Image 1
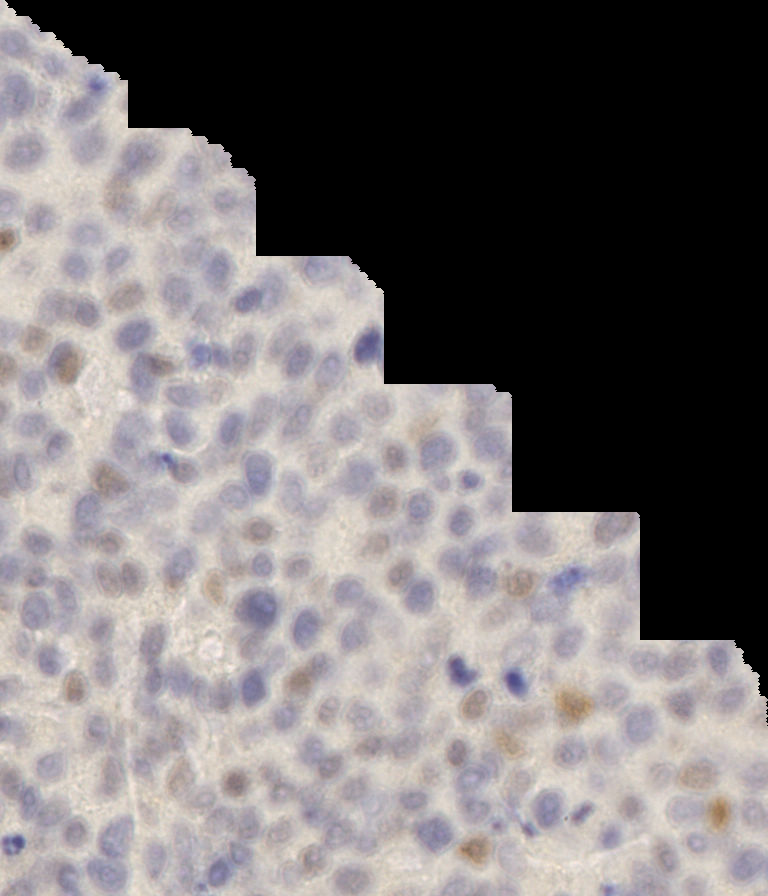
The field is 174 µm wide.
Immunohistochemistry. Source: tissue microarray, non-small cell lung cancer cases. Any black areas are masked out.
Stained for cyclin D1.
Tissue type: tumor tissue.
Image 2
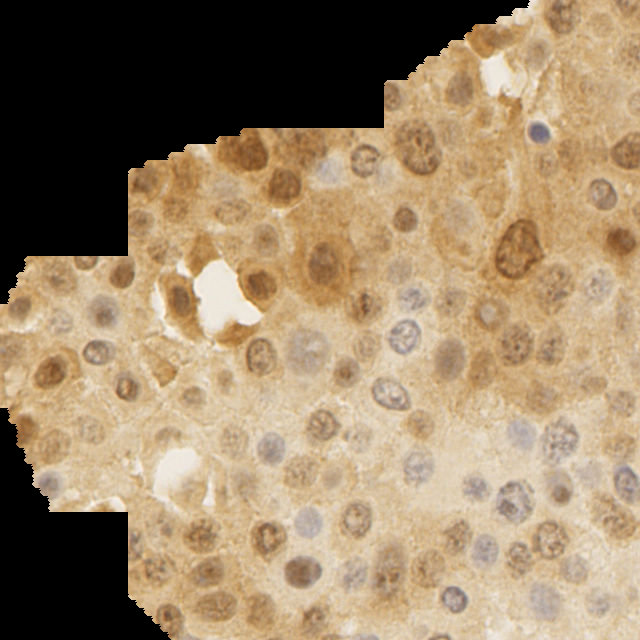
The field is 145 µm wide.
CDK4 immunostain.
This field shows tumor tissue.
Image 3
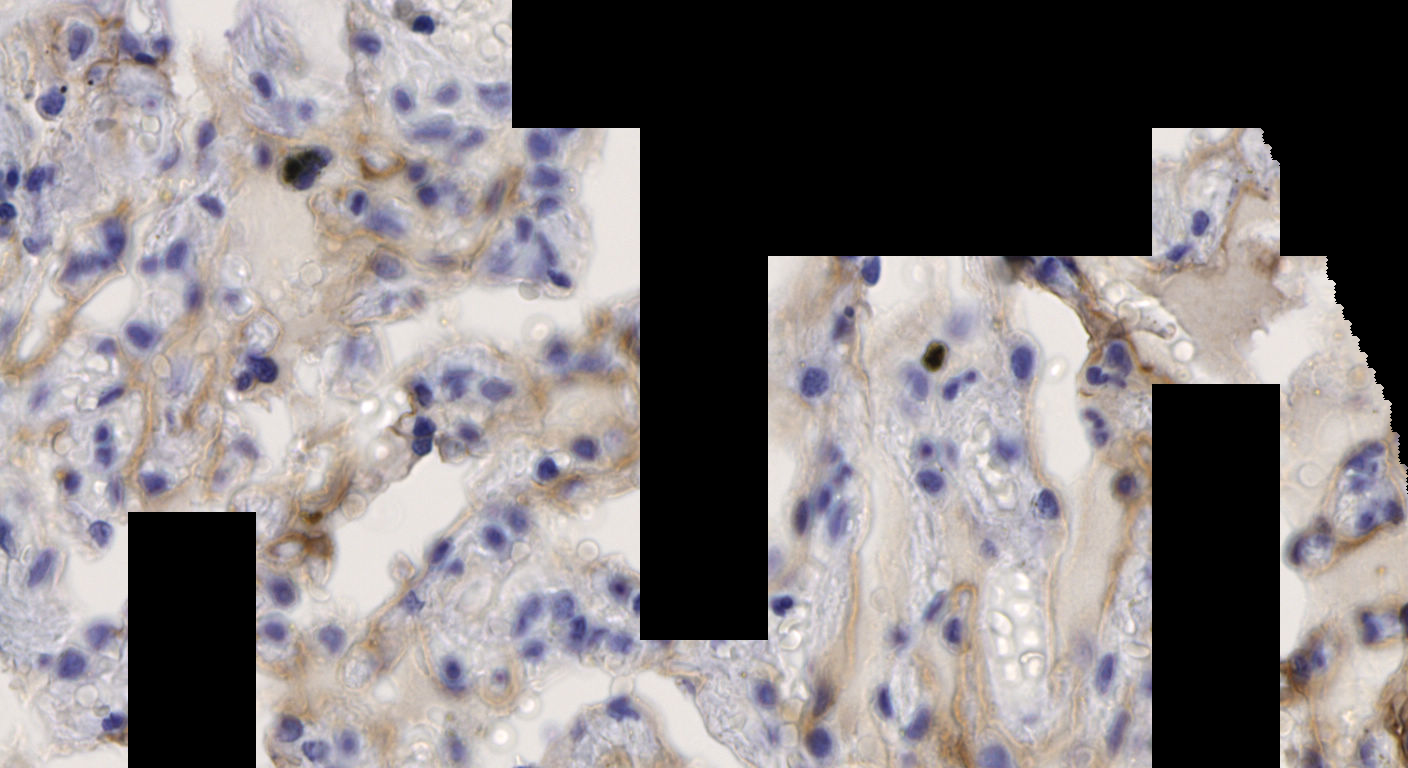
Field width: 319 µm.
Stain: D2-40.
The region was marked as alveoli.